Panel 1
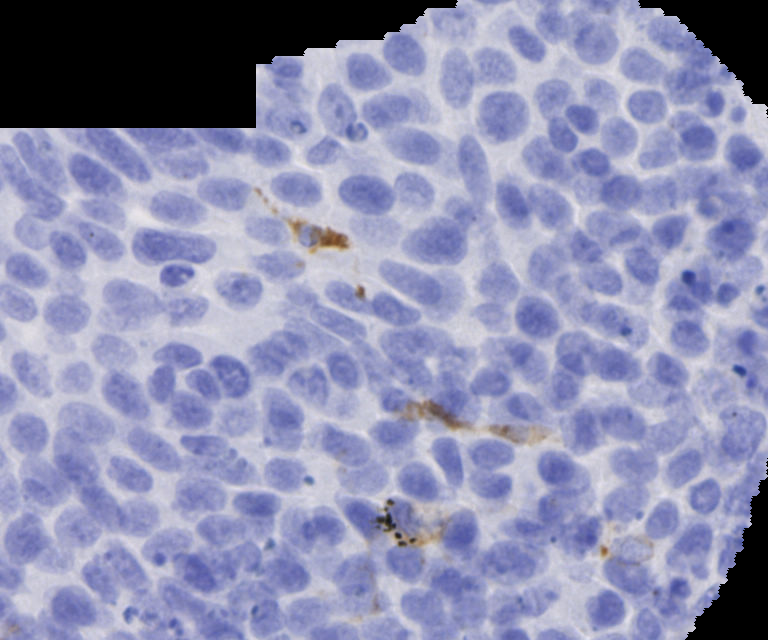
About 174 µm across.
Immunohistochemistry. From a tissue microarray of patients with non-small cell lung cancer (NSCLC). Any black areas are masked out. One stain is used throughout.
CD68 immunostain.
This field shows tumor.
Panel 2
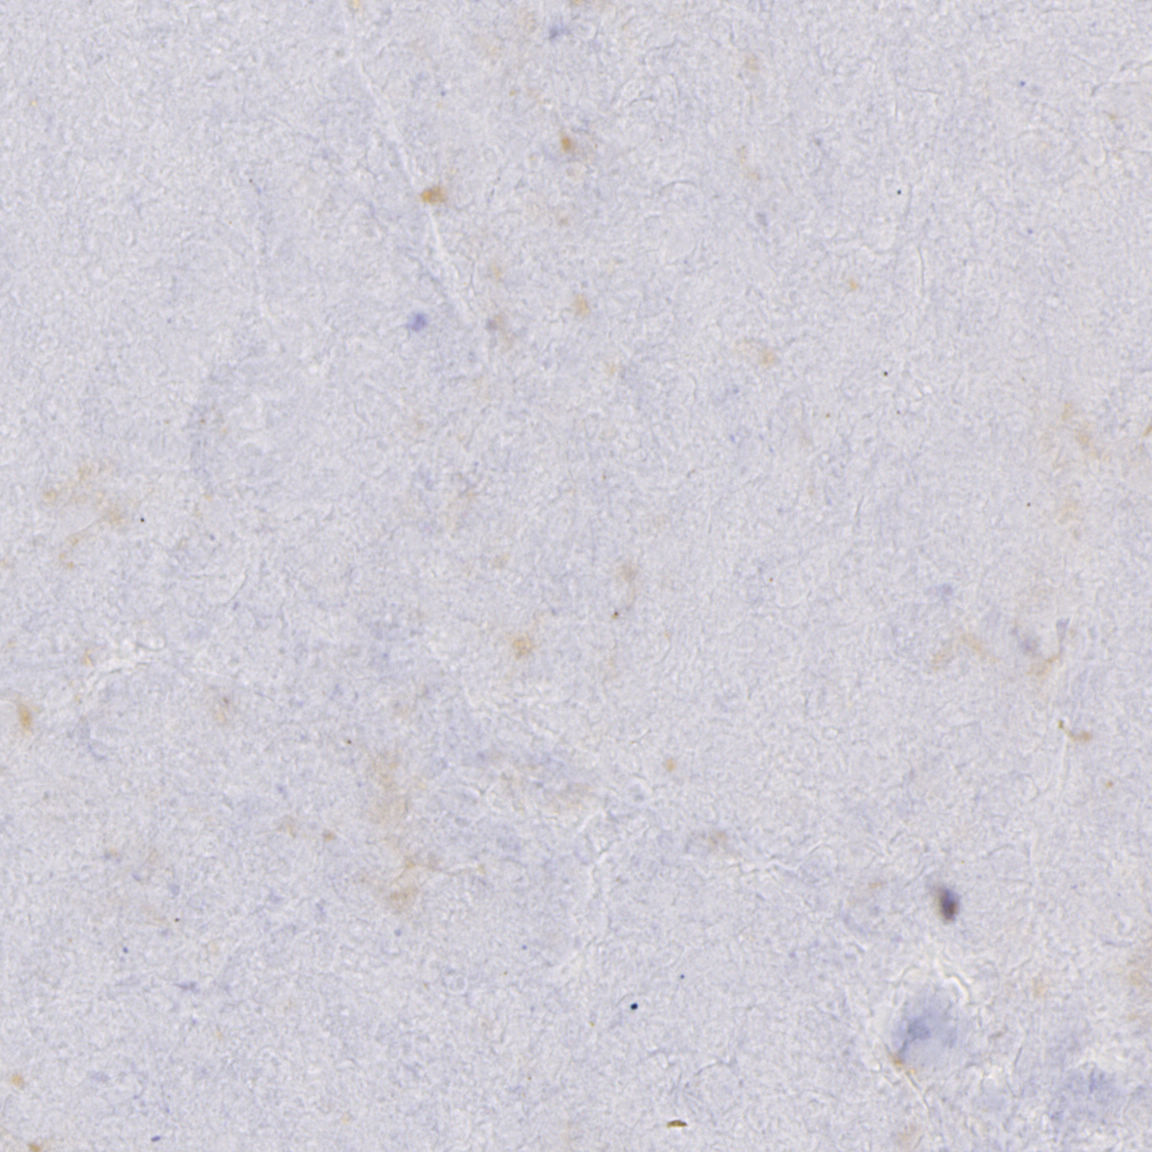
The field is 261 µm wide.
Tissue type: necrosis.
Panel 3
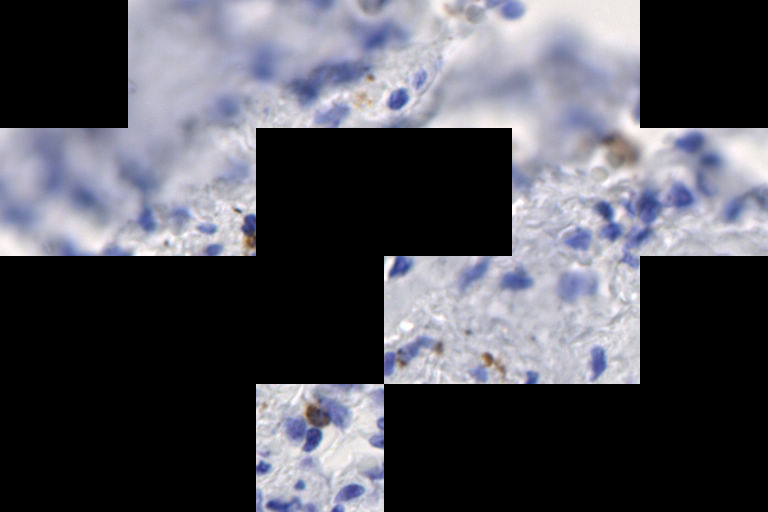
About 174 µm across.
Alveolar tissue.